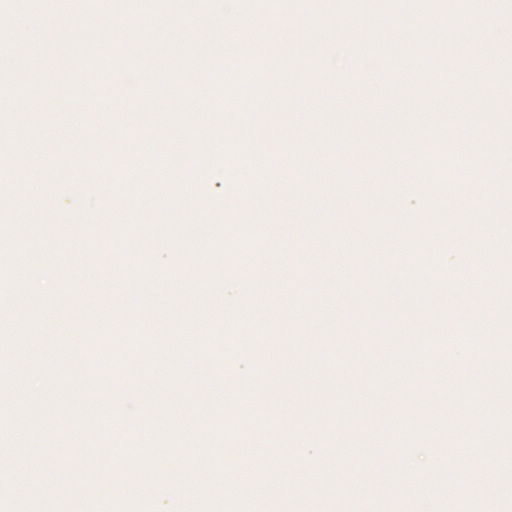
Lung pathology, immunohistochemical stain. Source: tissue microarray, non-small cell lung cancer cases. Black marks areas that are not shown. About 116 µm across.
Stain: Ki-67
Tissue: background